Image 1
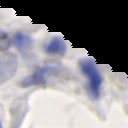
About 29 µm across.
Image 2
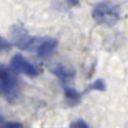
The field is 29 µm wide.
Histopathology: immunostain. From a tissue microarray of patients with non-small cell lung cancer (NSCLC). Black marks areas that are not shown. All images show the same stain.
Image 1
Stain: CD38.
Predominantly alveoli.
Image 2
Alveoli.